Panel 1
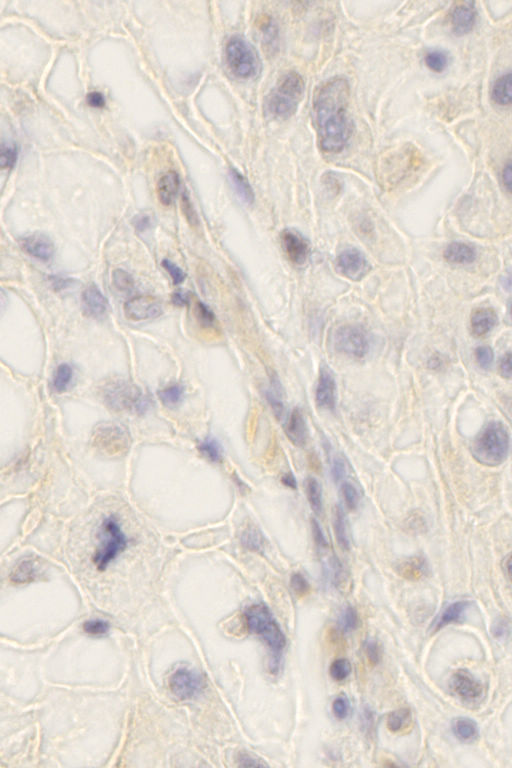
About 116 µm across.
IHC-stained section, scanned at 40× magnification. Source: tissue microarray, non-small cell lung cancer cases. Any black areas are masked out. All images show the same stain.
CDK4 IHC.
The field consists mainly of tumor tissue.
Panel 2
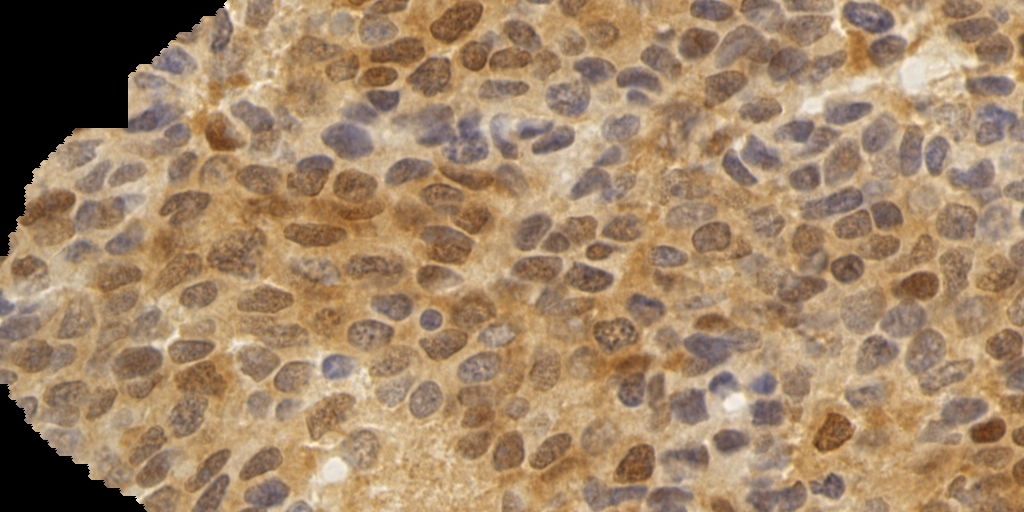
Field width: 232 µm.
Tumor tissue.